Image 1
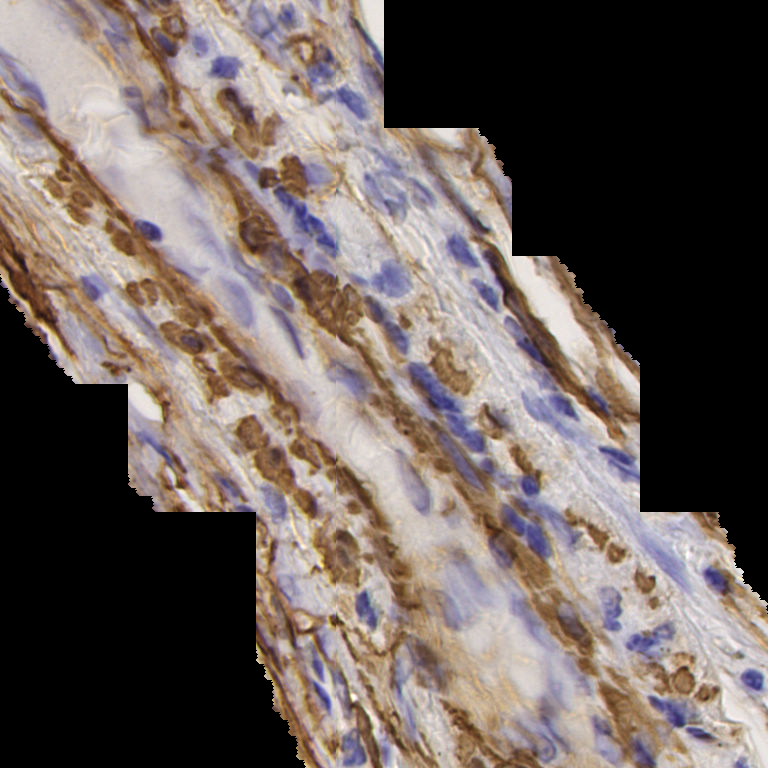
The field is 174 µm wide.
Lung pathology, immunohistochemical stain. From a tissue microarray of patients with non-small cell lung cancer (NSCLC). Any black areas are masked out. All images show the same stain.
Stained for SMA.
Tissue type: stroma.
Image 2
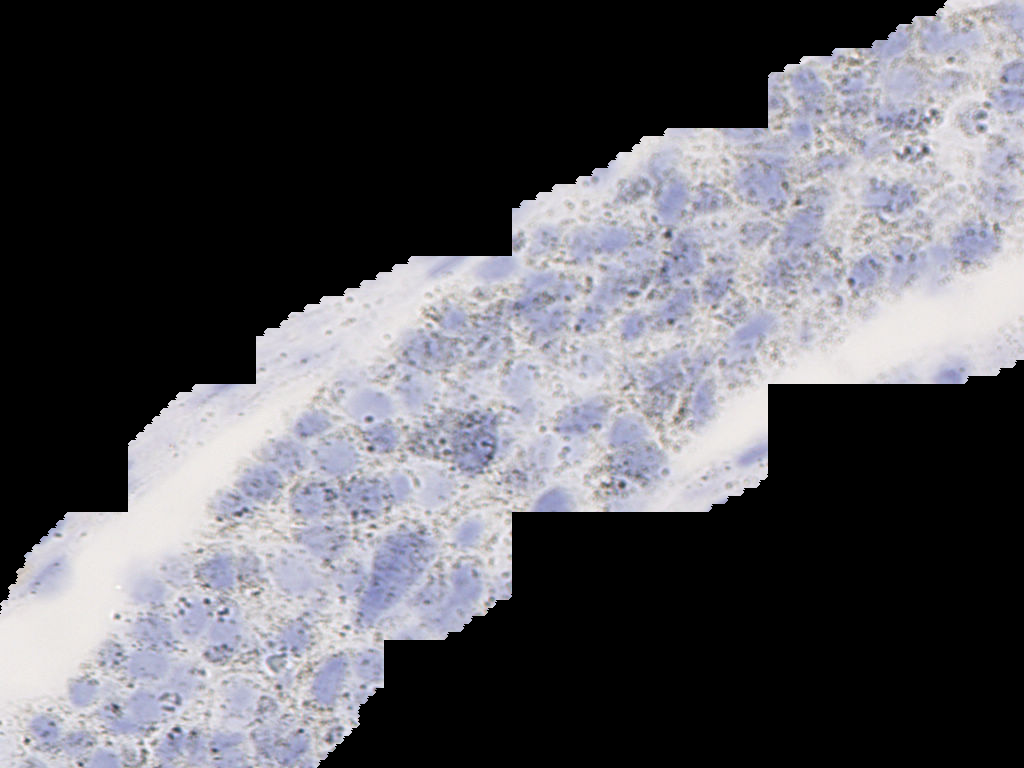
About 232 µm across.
The field consists mainly of tumor.